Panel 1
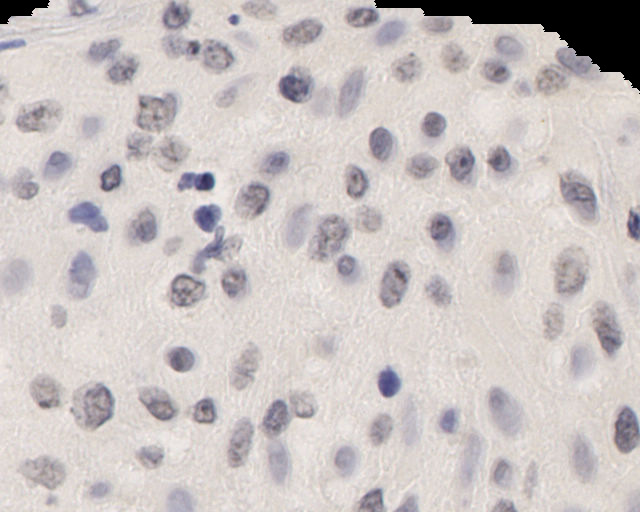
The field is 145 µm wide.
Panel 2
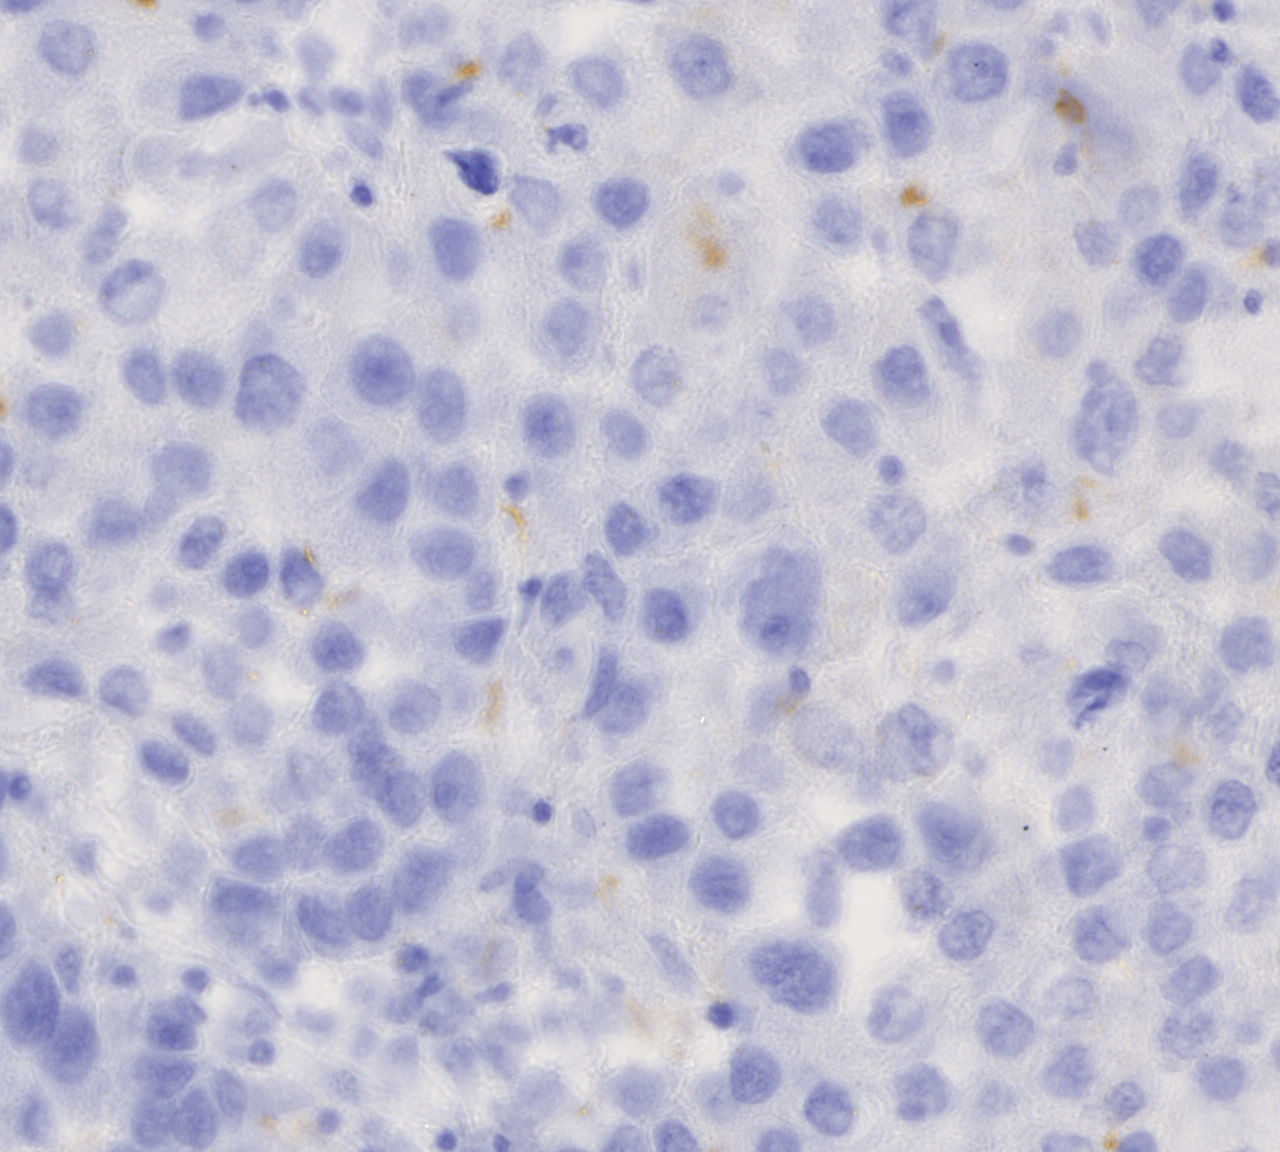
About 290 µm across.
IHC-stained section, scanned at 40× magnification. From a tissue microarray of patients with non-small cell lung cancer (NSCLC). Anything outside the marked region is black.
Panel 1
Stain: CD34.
The region was marked as tumor cells.
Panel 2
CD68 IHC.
Predominantly tumor cells.